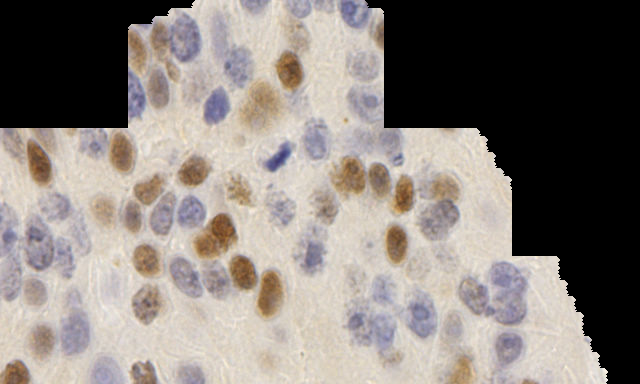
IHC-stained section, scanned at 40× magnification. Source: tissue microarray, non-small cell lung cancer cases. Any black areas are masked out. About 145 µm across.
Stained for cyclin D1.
Tumor.